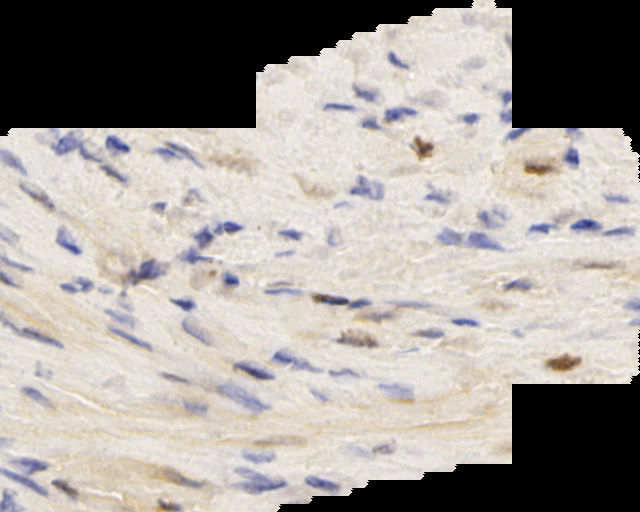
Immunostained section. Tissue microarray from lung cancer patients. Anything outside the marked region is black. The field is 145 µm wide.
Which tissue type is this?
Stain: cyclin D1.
Stroma.